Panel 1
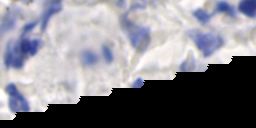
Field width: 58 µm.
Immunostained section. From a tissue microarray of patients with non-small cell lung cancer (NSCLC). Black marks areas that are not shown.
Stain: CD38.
Predominantly alveolar tissue.
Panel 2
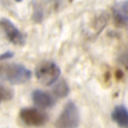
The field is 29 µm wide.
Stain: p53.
The field consists mainly of alveolar tissue.
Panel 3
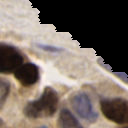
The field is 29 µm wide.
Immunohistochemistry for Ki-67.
The region was marked as tumor.